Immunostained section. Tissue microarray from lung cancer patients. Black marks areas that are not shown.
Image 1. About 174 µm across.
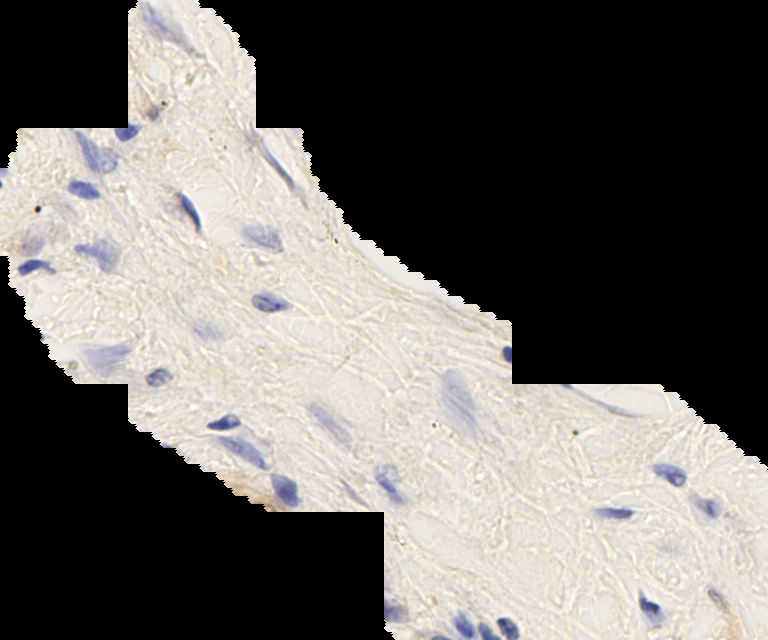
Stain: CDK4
Tissue: stroma
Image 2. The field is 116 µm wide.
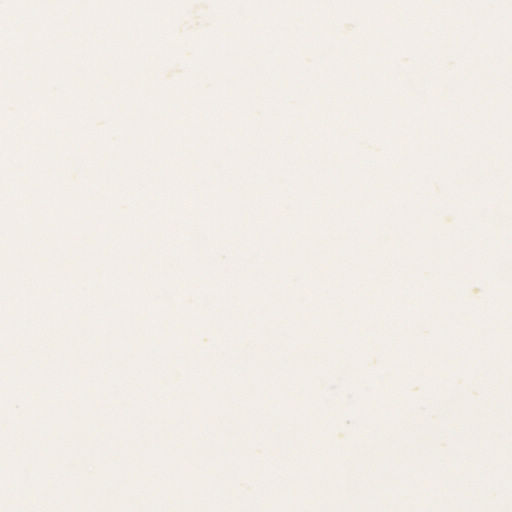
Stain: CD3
Tissue: background
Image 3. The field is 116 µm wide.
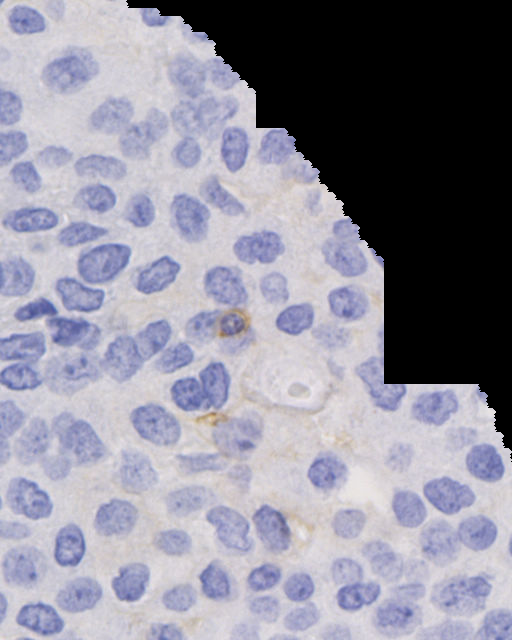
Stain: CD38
Tissue: tumor